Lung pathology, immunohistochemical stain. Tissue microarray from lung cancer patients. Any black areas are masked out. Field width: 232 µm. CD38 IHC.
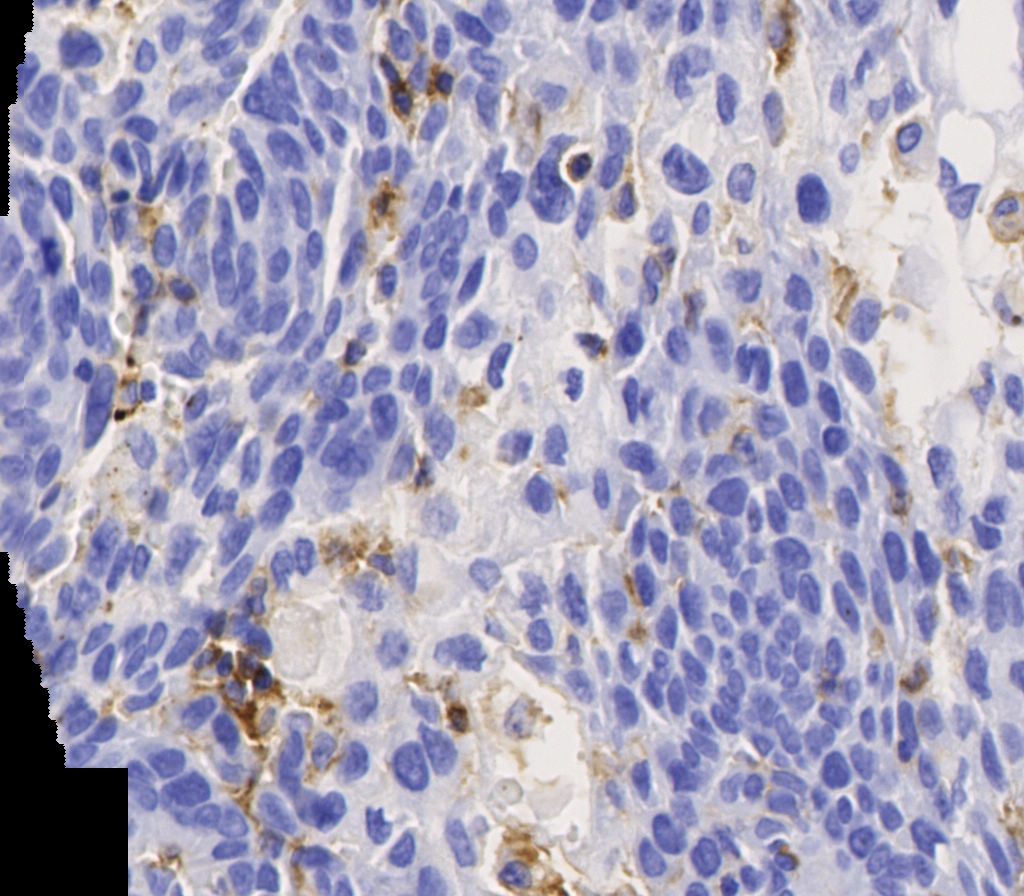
Tumor cells.